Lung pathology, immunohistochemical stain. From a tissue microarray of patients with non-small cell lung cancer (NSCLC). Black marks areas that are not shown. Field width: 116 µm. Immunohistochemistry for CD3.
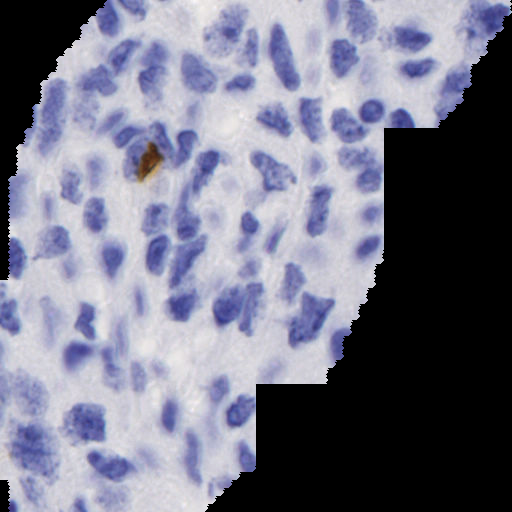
The field consists mainly of tumor.